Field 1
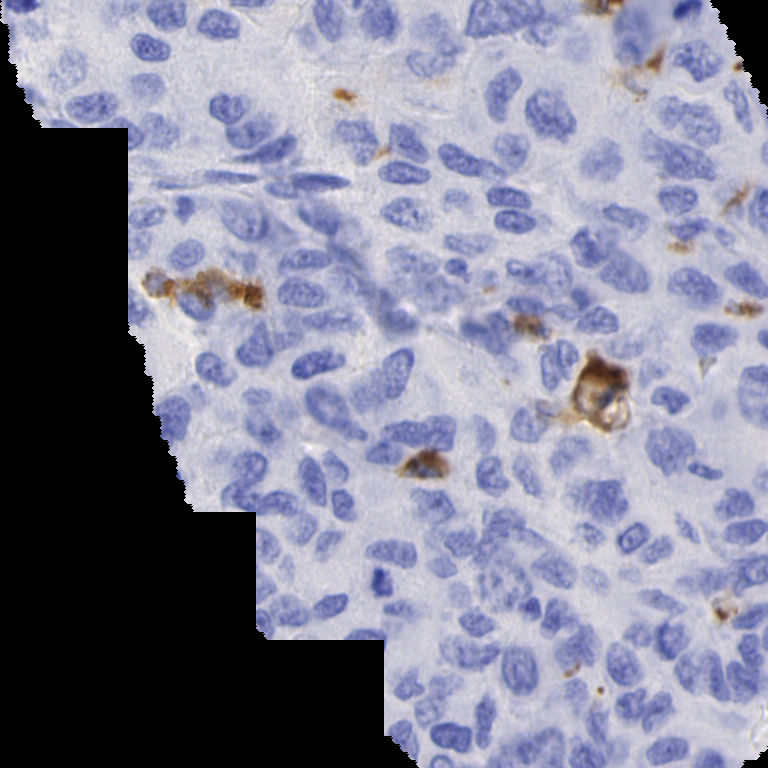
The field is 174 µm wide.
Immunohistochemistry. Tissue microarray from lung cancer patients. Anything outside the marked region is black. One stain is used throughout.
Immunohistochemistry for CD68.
Tumor tissue.
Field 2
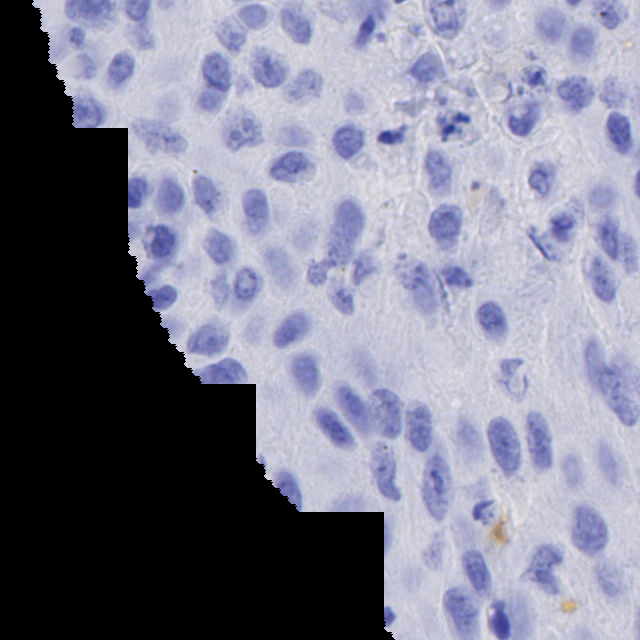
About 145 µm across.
Tumor tissue.
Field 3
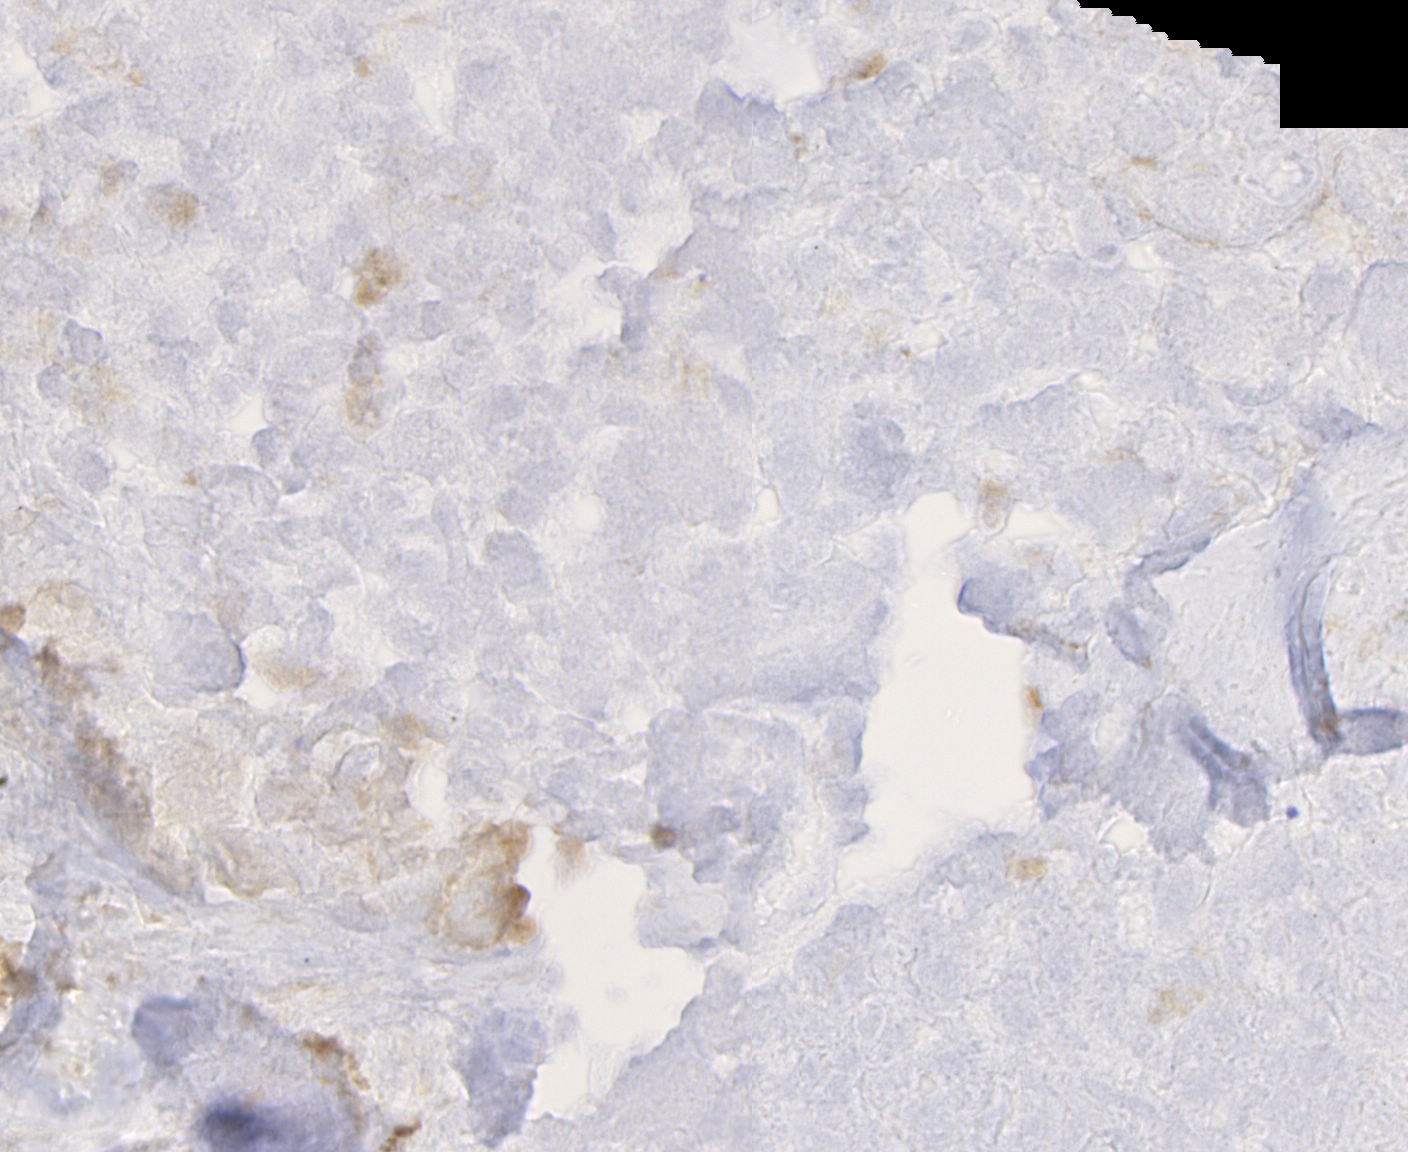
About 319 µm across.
This field shows necrosis.